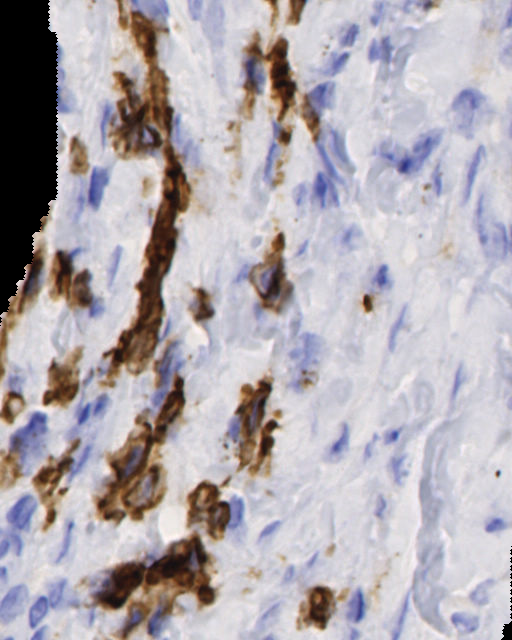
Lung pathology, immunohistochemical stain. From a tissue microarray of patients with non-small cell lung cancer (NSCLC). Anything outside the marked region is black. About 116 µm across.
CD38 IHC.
Tissue type: stroma.